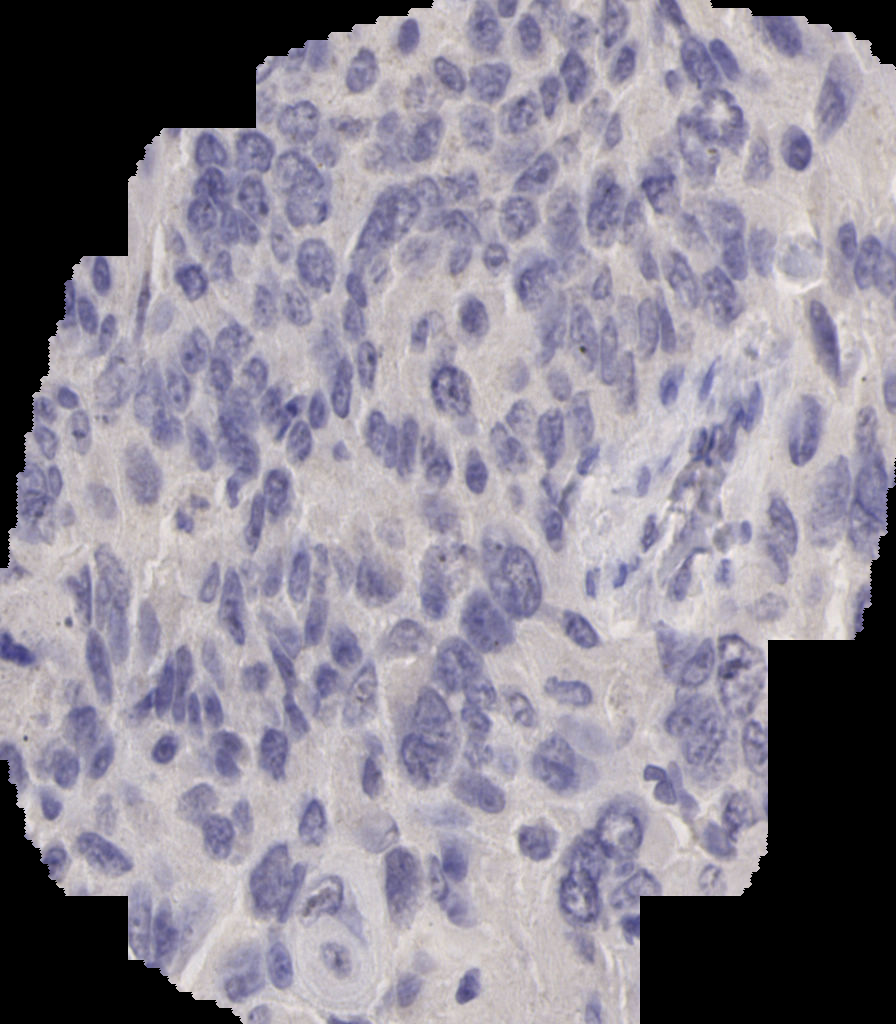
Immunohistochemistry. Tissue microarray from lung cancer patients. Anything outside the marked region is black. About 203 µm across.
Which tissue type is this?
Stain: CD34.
Tumor cells.